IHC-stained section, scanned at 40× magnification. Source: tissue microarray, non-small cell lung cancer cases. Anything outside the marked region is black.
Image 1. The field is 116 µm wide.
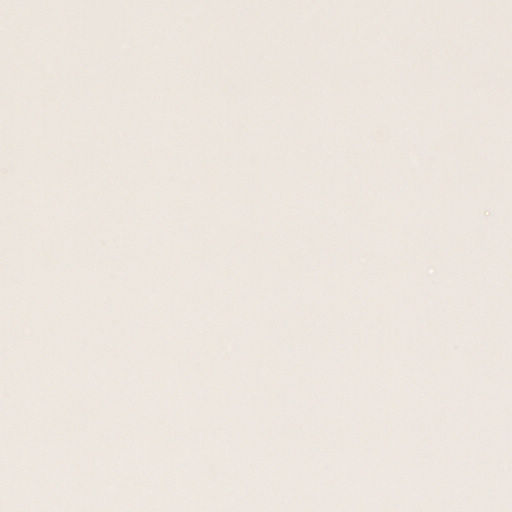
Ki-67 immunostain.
Tissue type: background.
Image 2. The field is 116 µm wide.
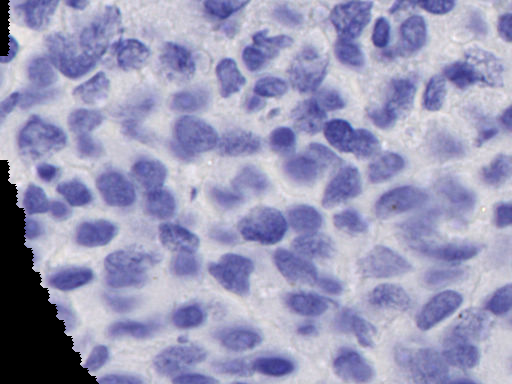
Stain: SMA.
The region was marked as tumor cells.
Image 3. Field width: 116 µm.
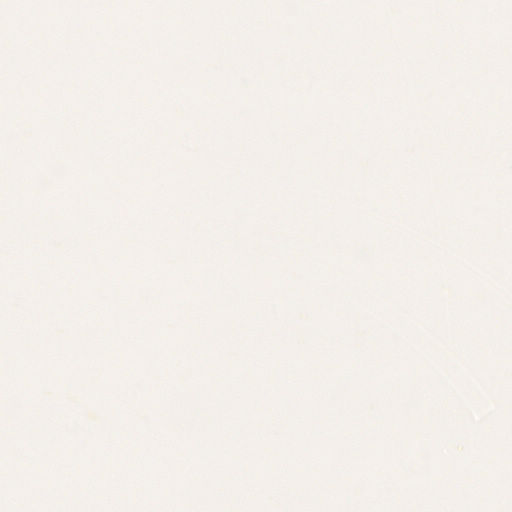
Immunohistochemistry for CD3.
Tissue type: background.
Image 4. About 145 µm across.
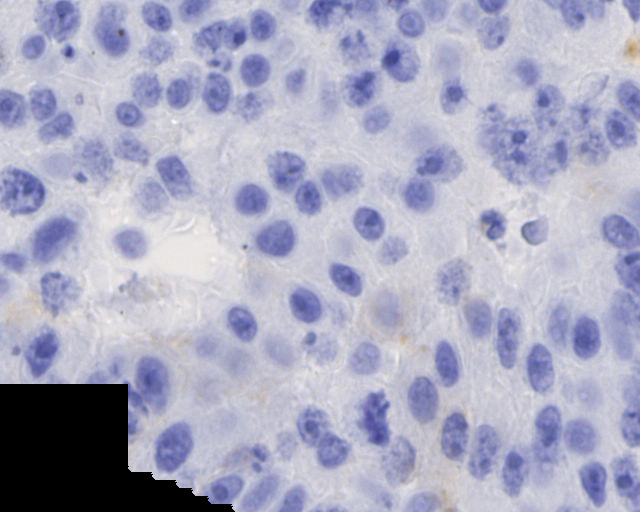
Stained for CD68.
Predominantly tumor cells.